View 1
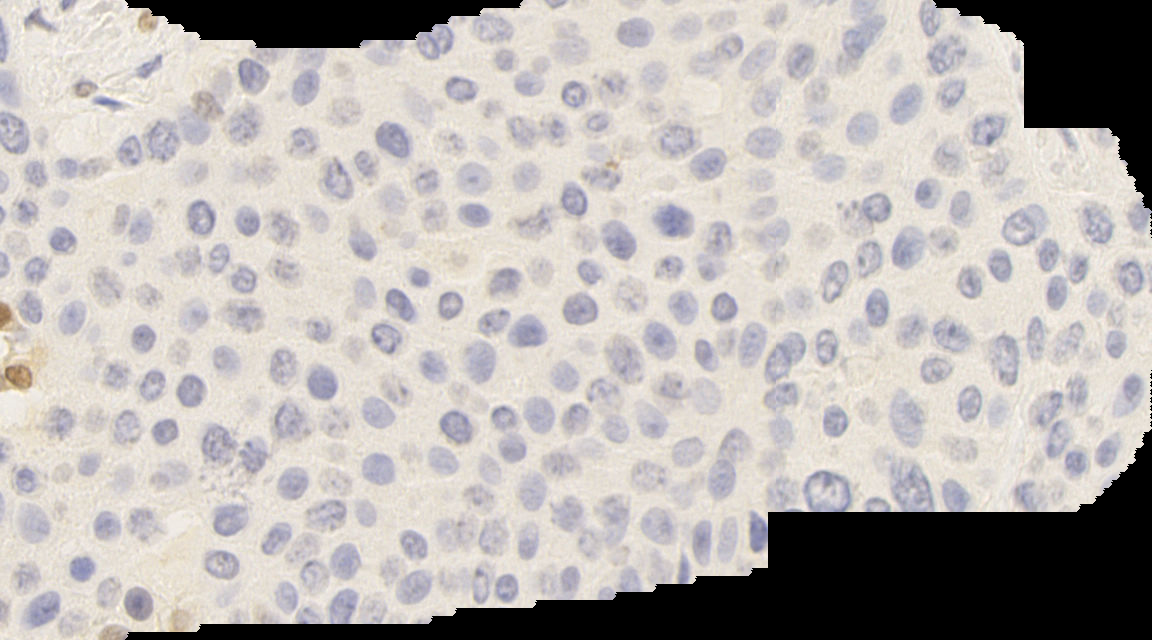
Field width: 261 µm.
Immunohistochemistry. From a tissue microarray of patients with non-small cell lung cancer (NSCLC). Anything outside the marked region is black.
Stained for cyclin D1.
Tissue type: tumor tissue.
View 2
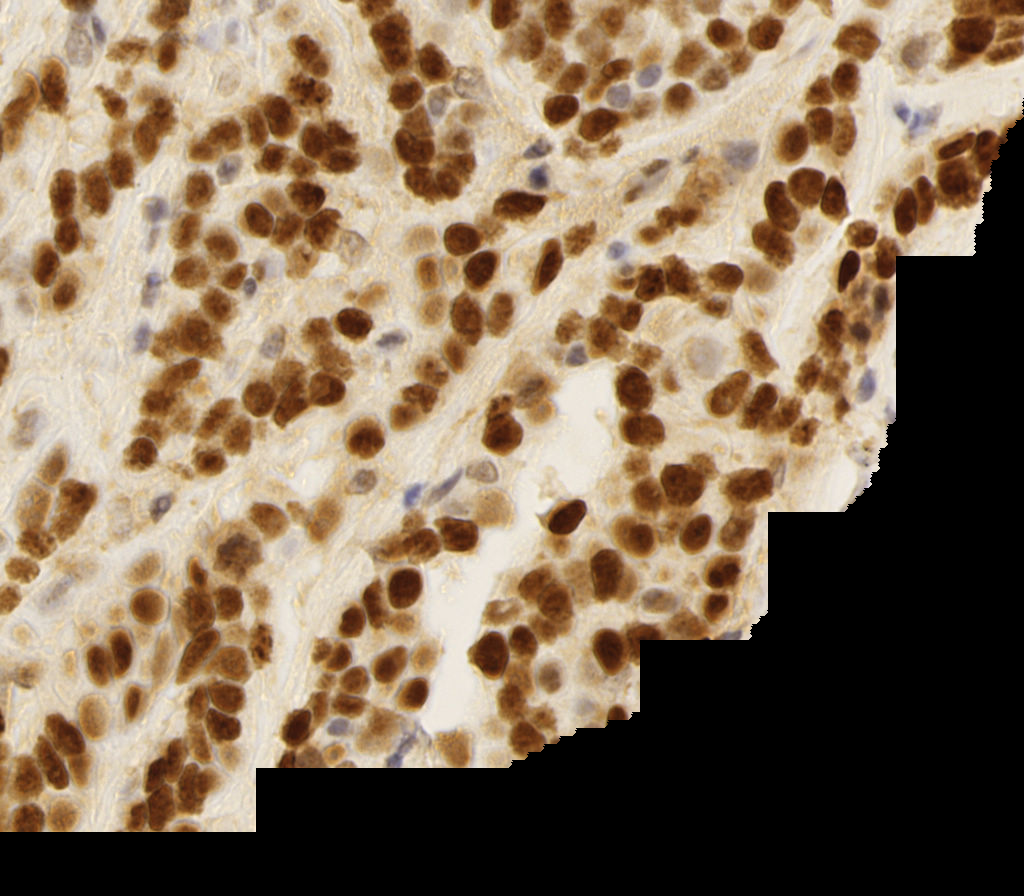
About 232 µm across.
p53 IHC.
This field shows tumor tissue.